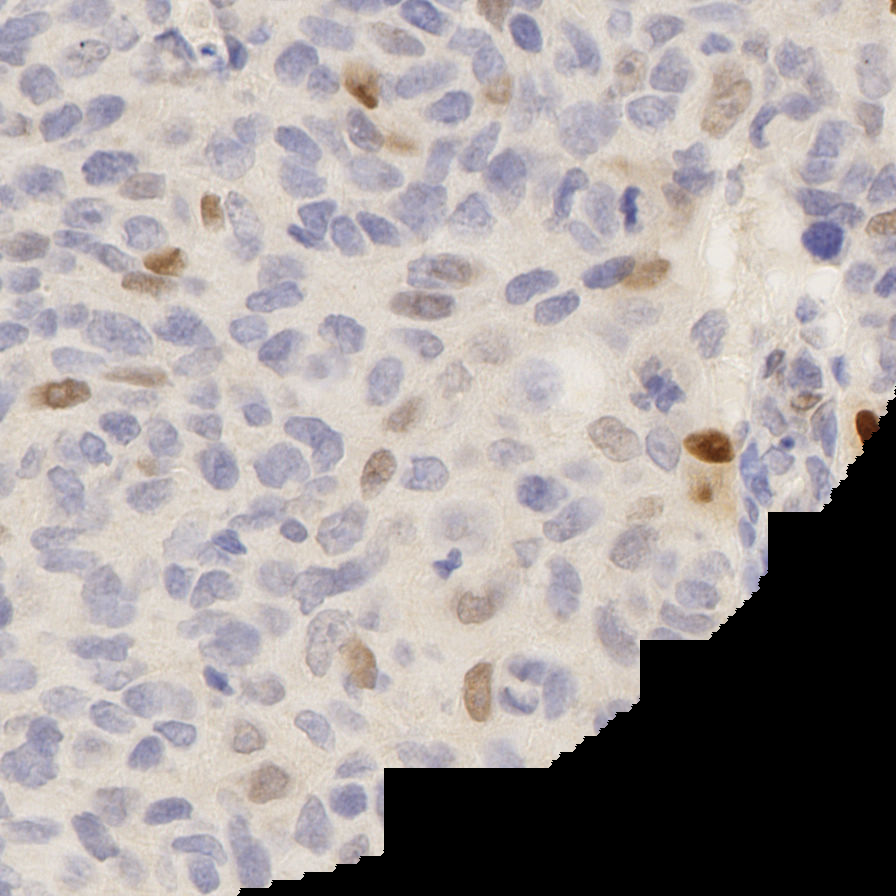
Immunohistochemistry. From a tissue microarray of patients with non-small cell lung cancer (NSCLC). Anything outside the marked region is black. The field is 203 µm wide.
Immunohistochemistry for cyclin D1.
{"tissue": "tumor"}